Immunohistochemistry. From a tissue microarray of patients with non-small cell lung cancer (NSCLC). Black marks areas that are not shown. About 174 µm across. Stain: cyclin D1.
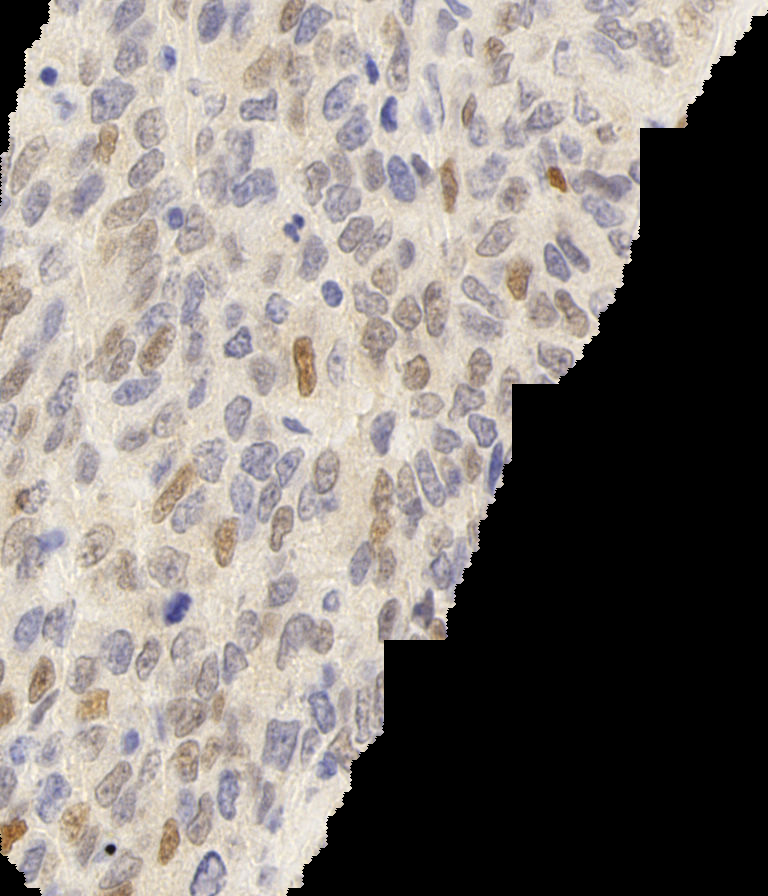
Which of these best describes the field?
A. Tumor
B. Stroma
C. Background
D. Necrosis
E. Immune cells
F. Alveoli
A. Tumor